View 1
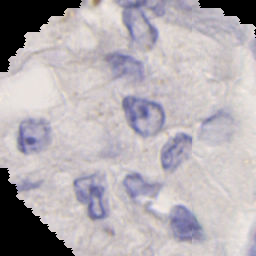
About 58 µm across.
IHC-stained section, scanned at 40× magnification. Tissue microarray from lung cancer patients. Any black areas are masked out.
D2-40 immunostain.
{"tissue": "tumor"}
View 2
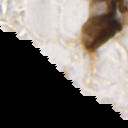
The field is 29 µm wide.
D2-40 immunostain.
{"tissue": "alveoli"}
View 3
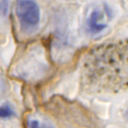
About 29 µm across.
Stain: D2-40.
{"tissue": "alveoli"}